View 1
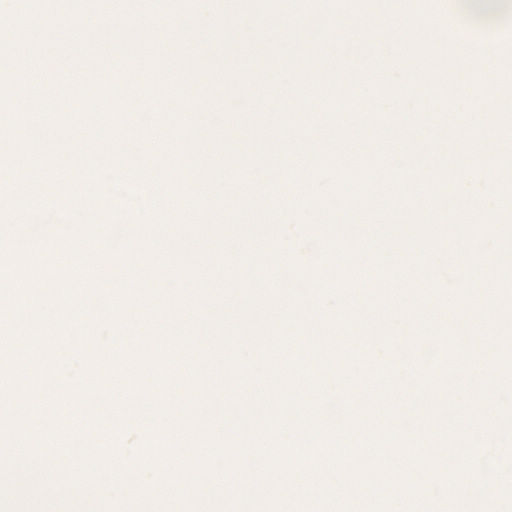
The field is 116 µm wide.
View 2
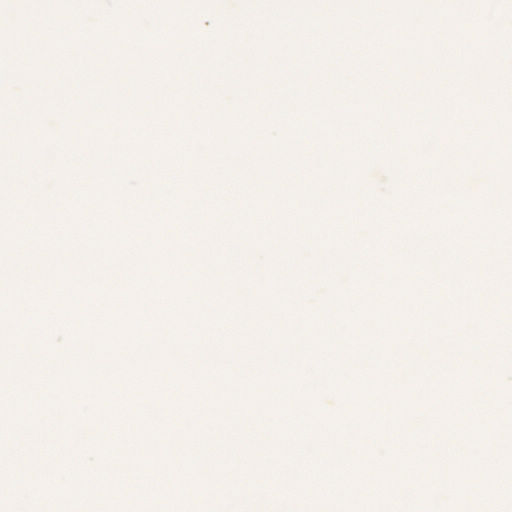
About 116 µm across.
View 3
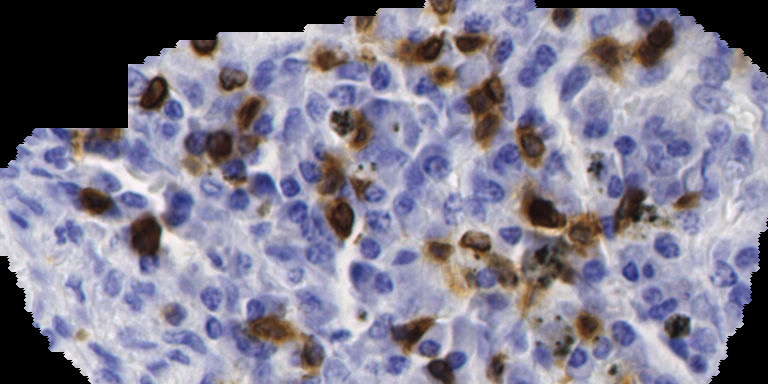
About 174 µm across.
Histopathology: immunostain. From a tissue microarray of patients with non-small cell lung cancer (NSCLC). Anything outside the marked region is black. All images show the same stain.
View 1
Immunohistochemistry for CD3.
Tissue type: background.
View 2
Background.
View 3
Tissue type: immune cells.